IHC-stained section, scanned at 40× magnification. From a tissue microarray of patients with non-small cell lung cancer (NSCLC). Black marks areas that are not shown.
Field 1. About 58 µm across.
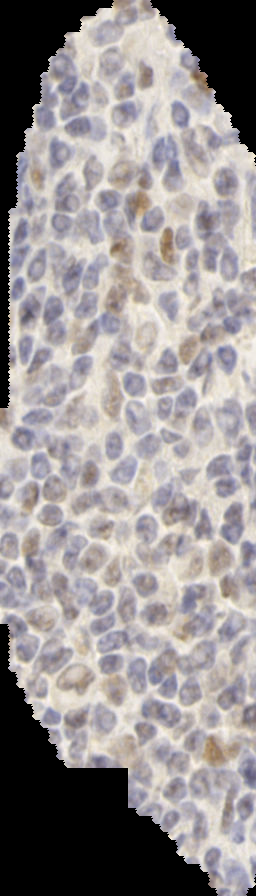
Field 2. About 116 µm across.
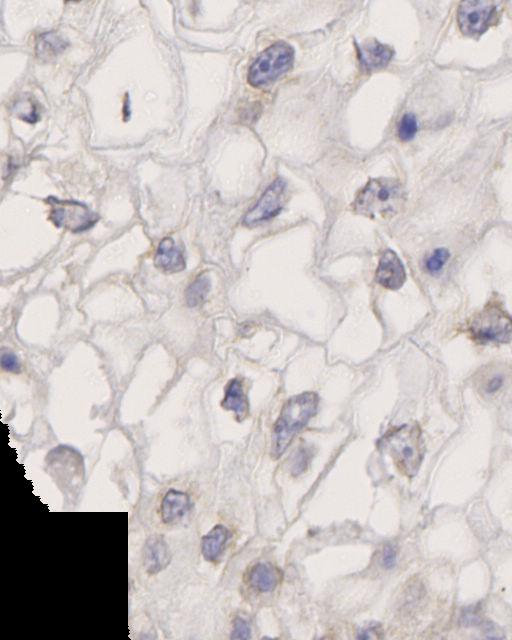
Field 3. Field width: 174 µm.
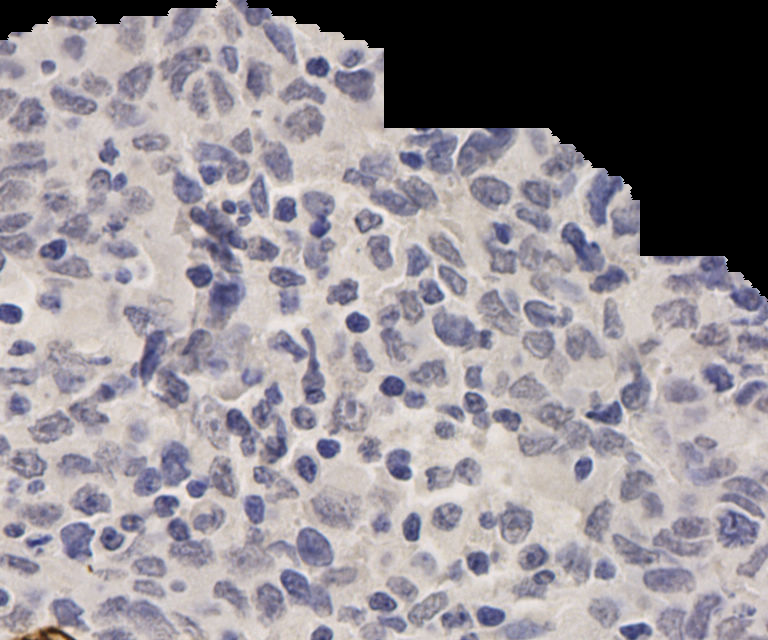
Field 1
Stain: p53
Tissue: immune cells
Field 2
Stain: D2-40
Tissue: tumor
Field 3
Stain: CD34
Tissue: tumor